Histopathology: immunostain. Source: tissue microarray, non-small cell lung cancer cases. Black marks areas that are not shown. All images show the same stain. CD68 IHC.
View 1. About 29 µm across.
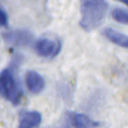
Alveoli.
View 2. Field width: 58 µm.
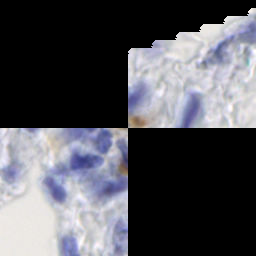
Tissue type: alveoli.